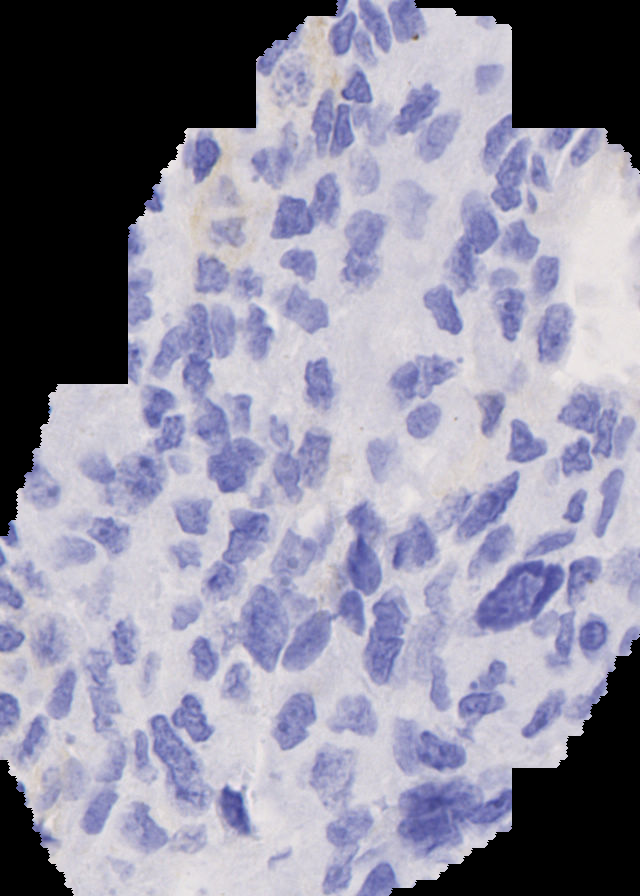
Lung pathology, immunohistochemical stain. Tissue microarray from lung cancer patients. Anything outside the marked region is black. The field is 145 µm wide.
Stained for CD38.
Tumor cells.